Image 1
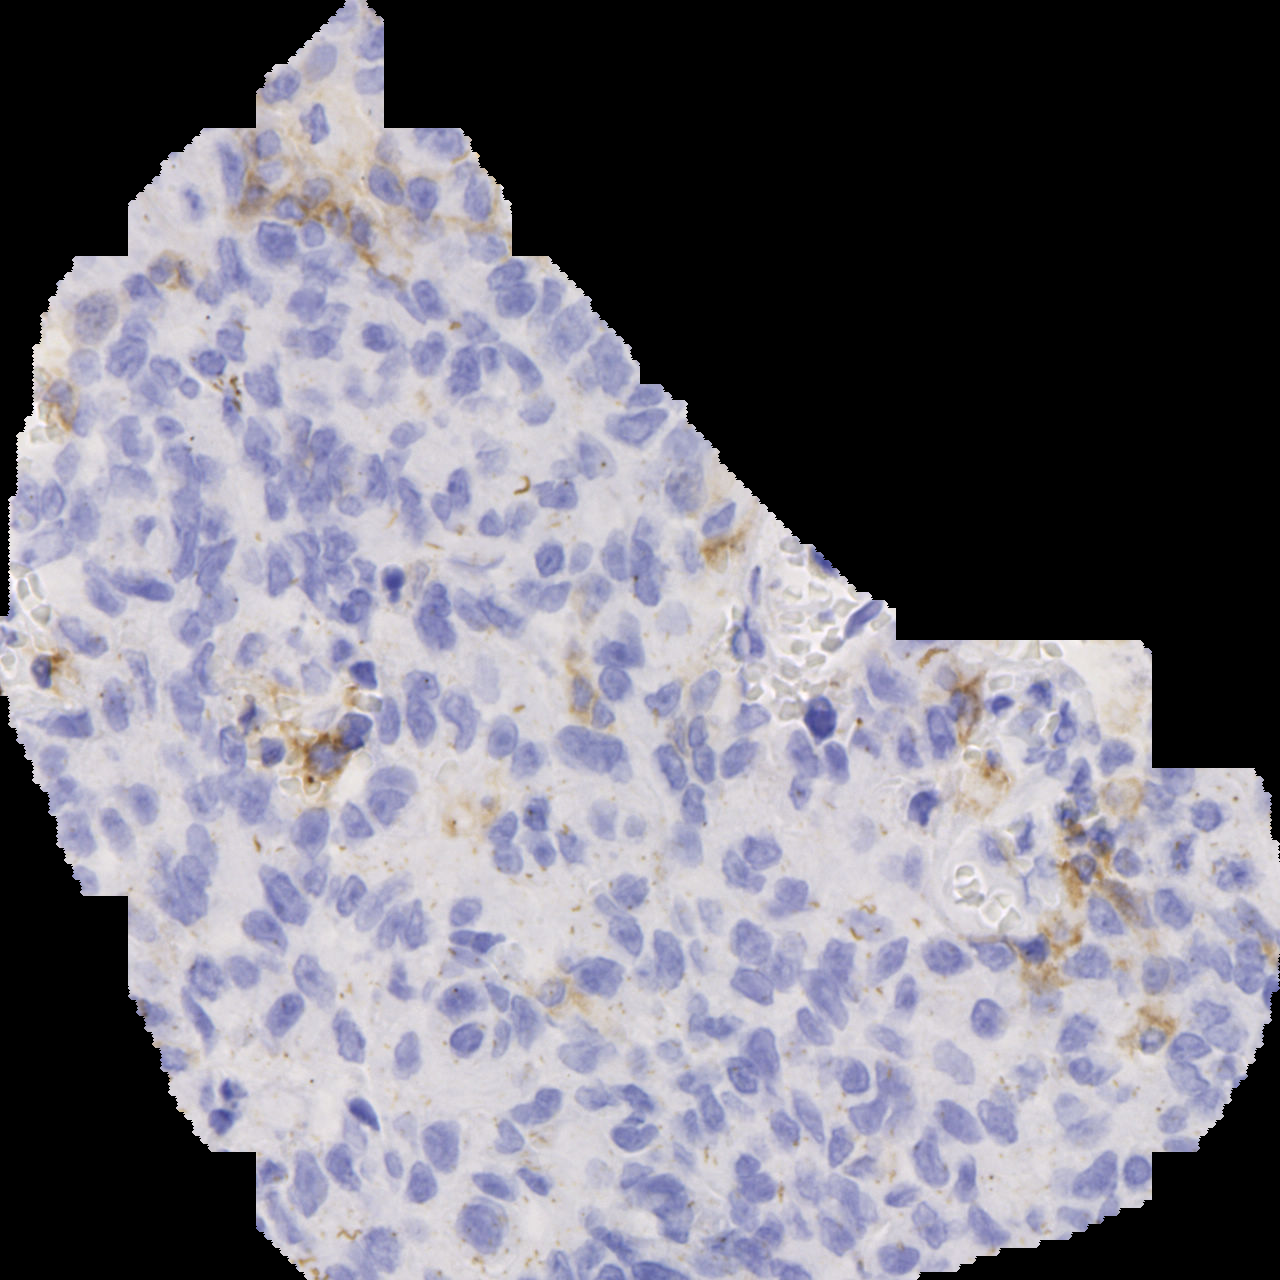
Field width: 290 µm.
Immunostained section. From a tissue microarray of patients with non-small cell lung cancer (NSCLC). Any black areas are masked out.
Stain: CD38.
The region was marked as tumor.
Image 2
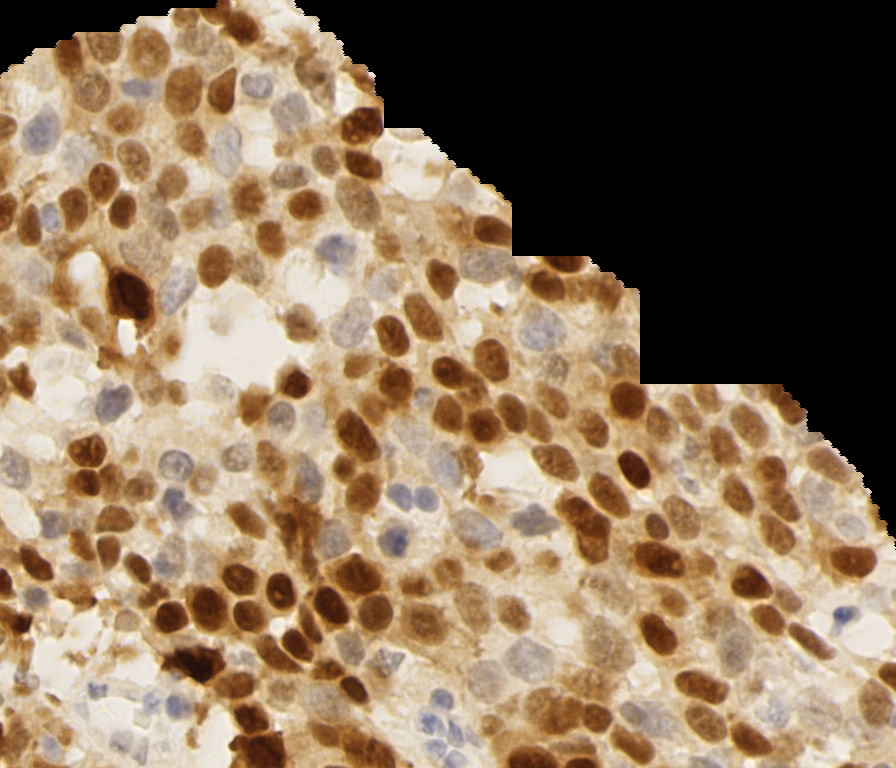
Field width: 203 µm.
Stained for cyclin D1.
Tumor.
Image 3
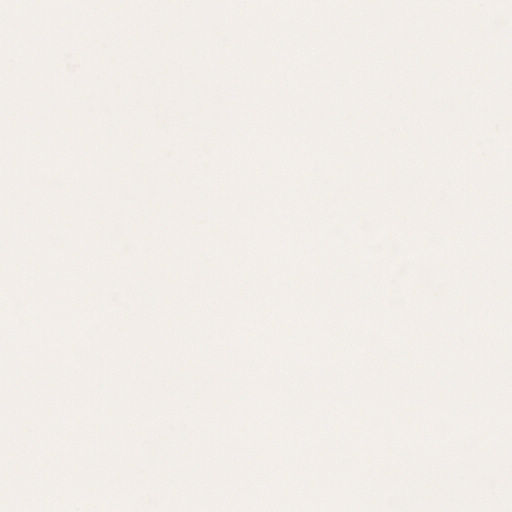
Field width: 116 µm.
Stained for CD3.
Background.